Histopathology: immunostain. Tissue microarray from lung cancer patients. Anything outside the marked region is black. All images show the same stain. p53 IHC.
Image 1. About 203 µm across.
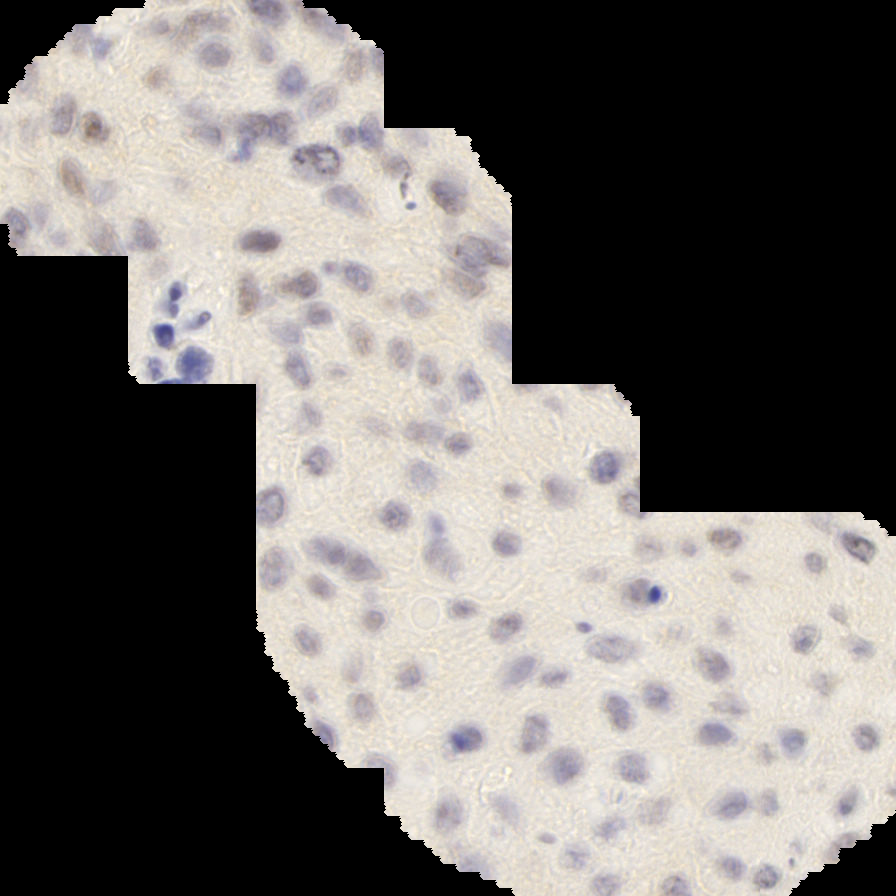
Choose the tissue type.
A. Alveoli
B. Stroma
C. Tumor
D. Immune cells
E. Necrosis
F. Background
C. Tumor
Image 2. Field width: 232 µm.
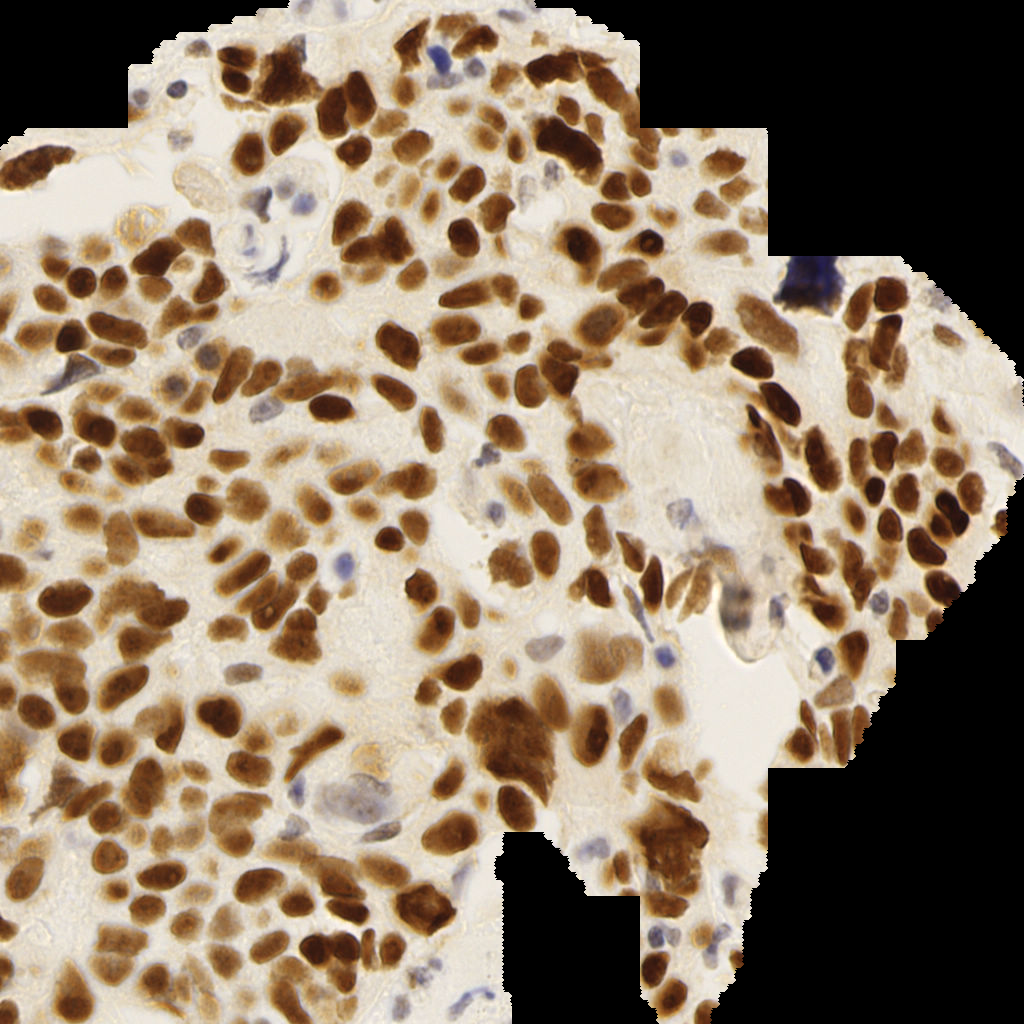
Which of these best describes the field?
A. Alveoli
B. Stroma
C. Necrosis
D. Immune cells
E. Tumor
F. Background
E. Tumor